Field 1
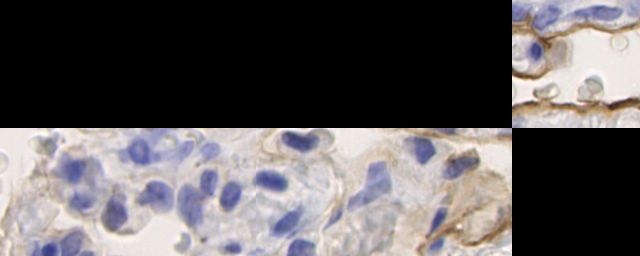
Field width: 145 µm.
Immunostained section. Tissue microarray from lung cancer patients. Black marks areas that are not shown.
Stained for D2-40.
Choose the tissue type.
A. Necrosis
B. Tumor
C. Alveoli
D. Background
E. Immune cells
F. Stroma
C. Alveoli
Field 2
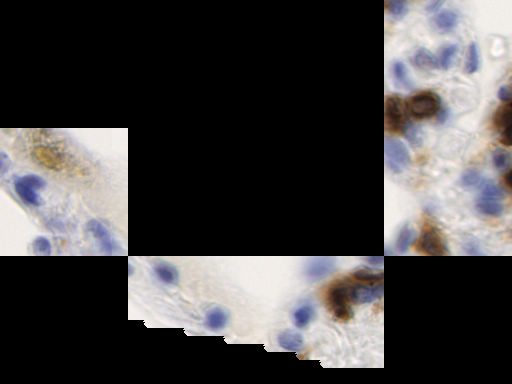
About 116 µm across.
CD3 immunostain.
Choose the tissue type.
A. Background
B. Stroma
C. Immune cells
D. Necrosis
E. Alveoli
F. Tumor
E. Alveoli